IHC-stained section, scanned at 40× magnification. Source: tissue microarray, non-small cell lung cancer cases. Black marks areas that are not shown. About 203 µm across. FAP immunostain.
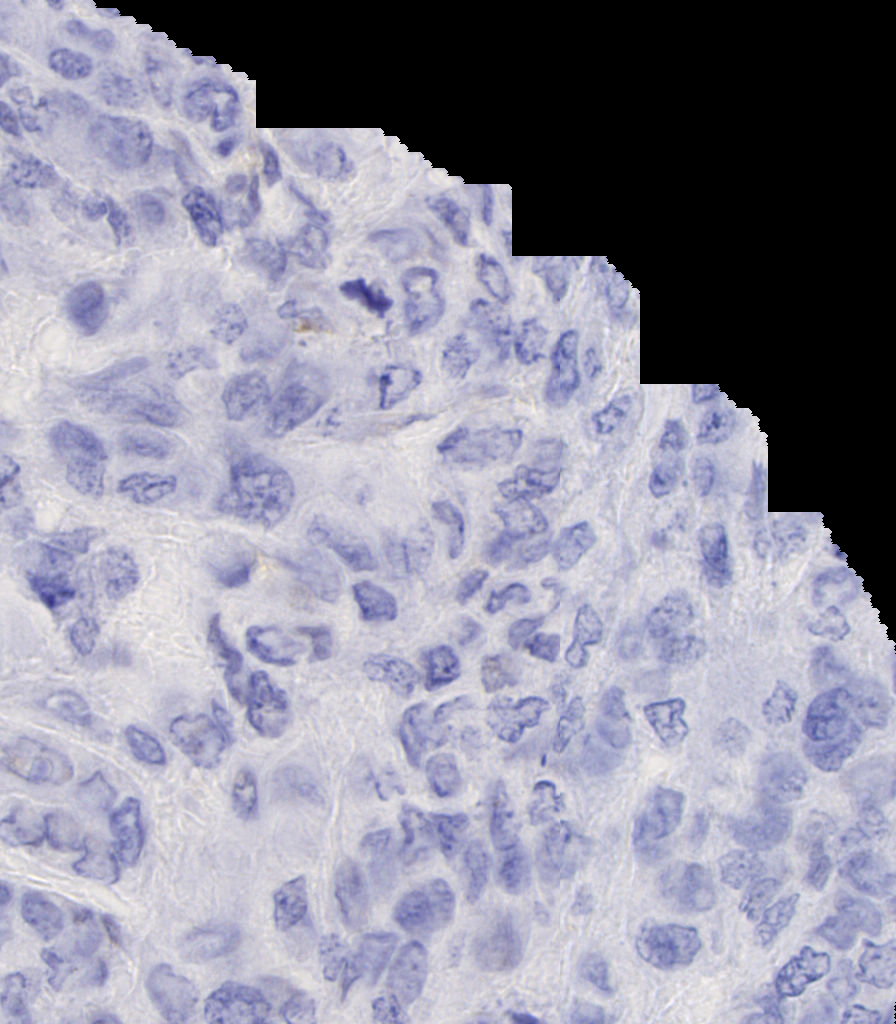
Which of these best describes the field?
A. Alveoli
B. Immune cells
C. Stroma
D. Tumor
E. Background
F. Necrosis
D. Tumor